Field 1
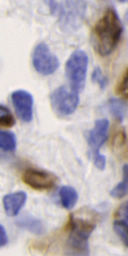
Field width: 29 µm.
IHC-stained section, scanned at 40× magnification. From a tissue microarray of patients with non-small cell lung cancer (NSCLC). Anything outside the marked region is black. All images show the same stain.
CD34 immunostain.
Alveolar tissue.
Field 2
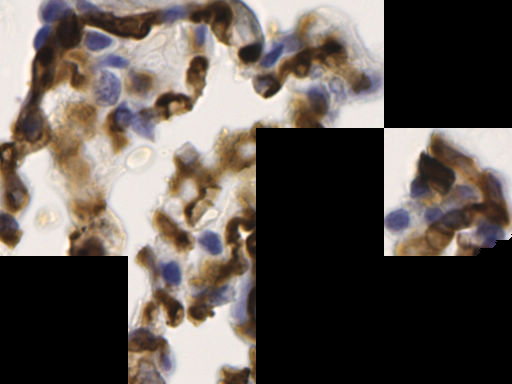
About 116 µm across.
This field shows alveolar tissue.
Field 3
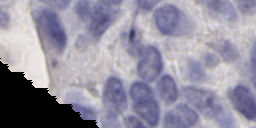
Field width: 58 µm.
The region was marked as tumor.
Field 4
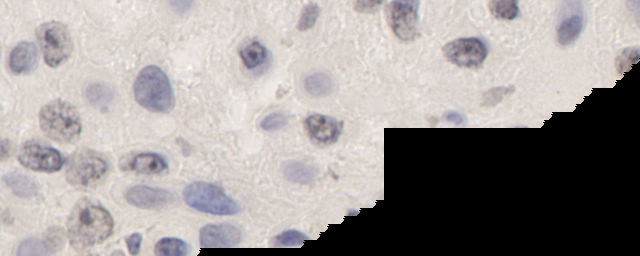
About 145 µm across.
Tissue type: tumor.